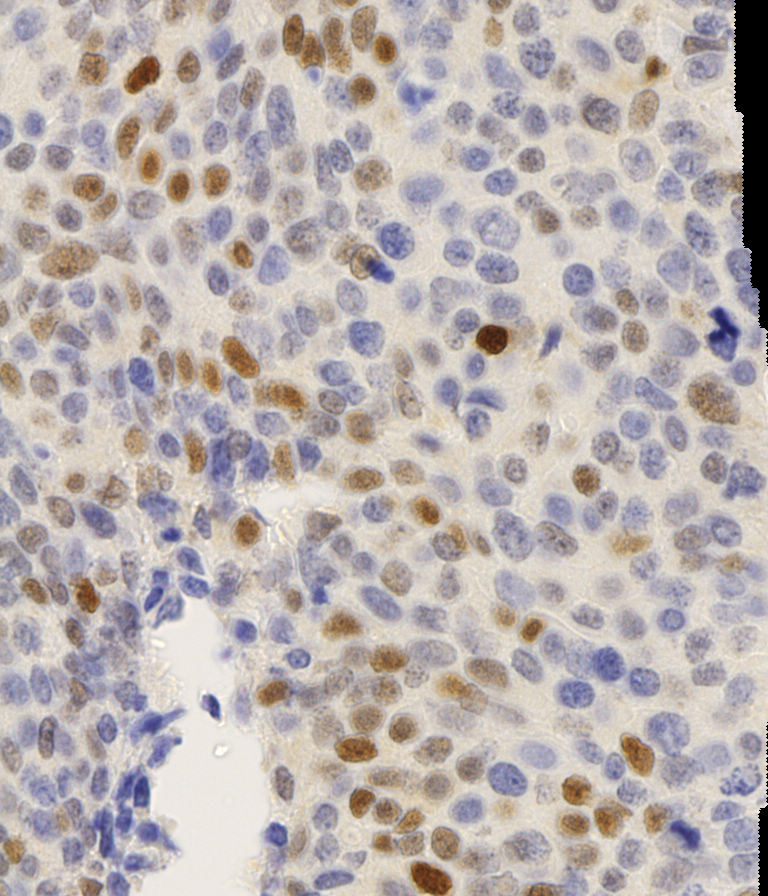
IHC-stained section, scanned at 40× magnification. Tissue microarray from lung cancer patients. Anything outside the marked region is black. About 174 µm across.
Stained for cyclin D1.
{"tissue": "tumor"}